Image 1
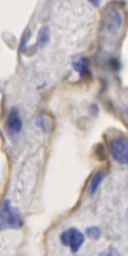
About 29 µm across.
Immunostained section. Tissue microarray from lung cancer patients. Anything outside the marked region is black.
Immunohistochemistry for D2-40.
Predominantly alveolar tissue.
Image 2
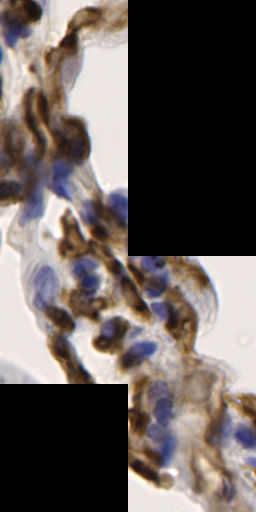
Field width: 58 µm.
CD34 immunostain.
This field shows alveolar tissue.
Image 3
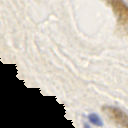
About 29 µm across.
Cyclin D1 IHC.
Tumor cells.
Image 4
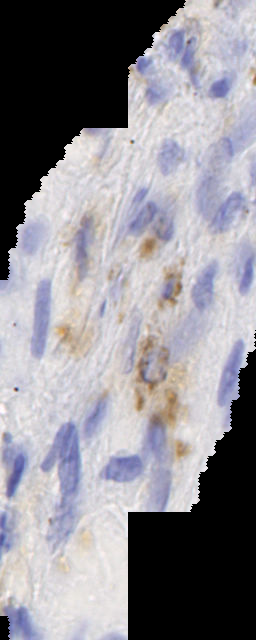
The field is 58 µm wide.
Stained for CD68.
Tissue type: stromal tissue.